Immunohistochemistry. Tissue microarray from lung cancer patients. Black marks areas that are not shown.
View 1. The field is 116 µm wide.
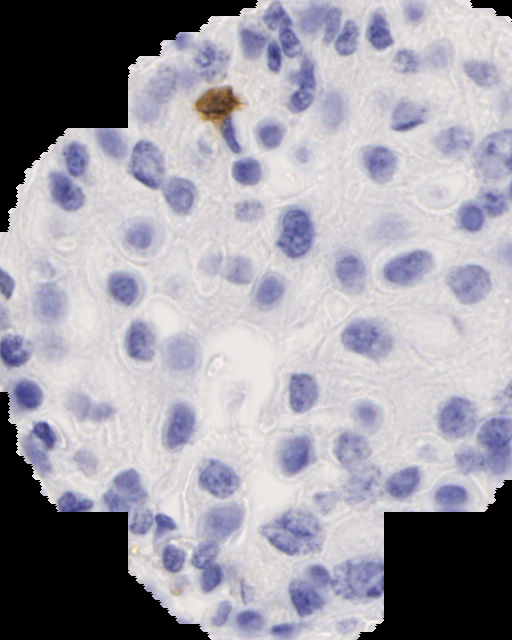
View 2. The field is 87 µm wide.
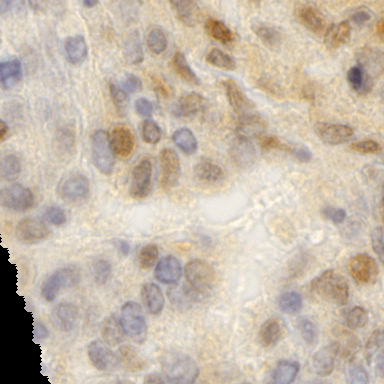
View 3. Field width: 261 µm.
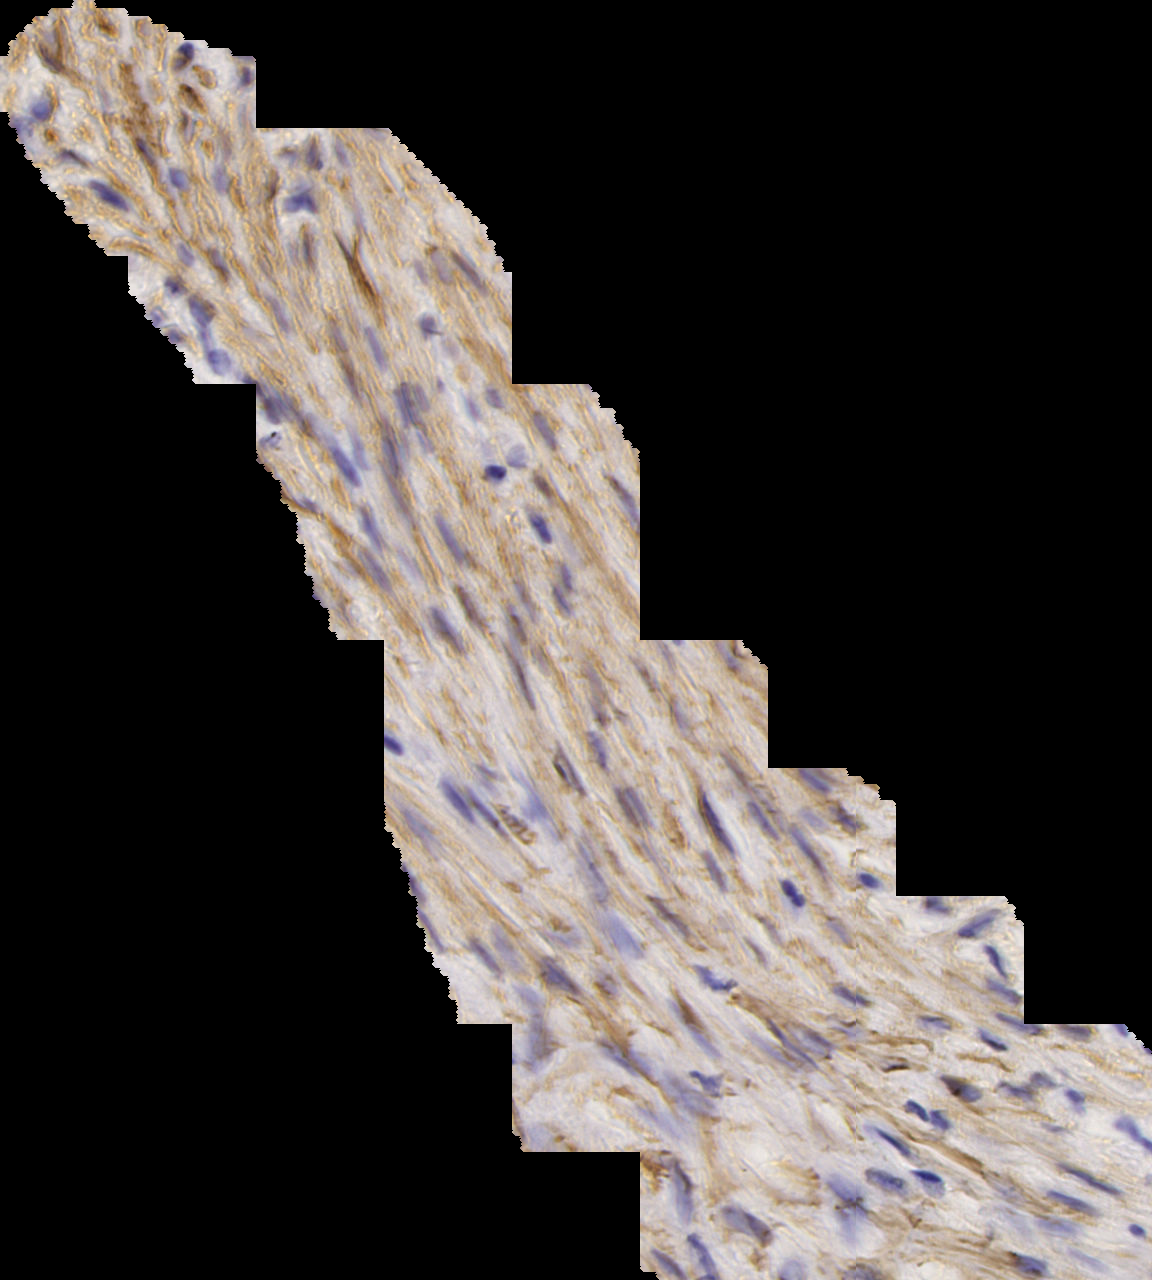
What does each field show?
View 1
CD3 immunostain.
Tumor.
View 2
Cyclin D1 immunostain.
Tumor.
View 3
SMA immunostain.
Stromal tissue.